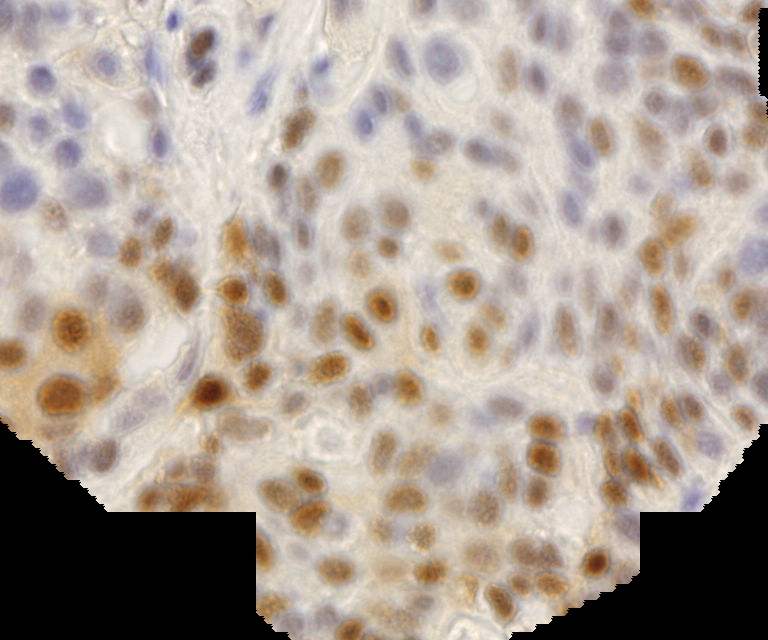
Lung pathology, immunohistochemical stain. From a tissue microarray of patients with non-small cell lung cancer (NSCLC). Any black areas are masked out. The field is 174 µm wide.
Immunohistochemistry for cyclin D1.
{"tissue": "tumor"}